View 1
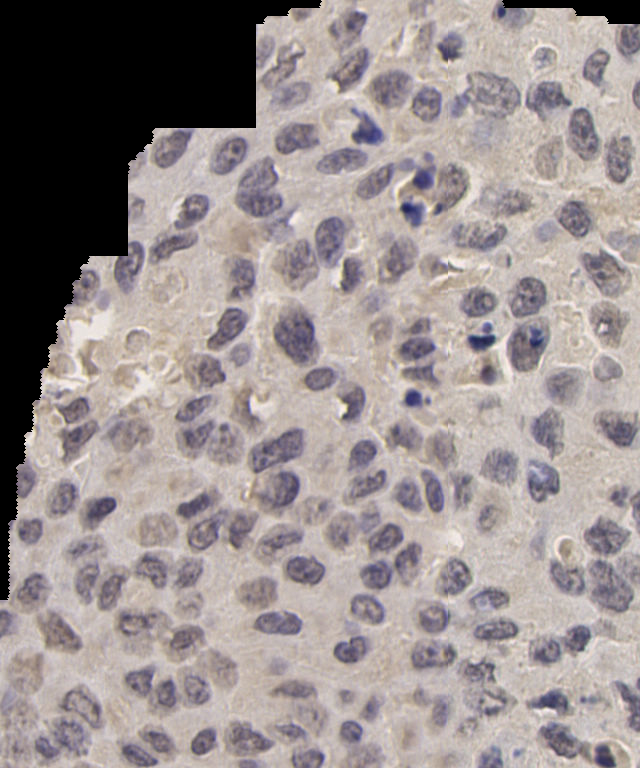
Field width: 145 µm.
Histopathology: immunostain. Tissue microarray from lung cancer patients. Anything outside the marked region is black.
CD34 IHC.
Tissue type: tumor cells.
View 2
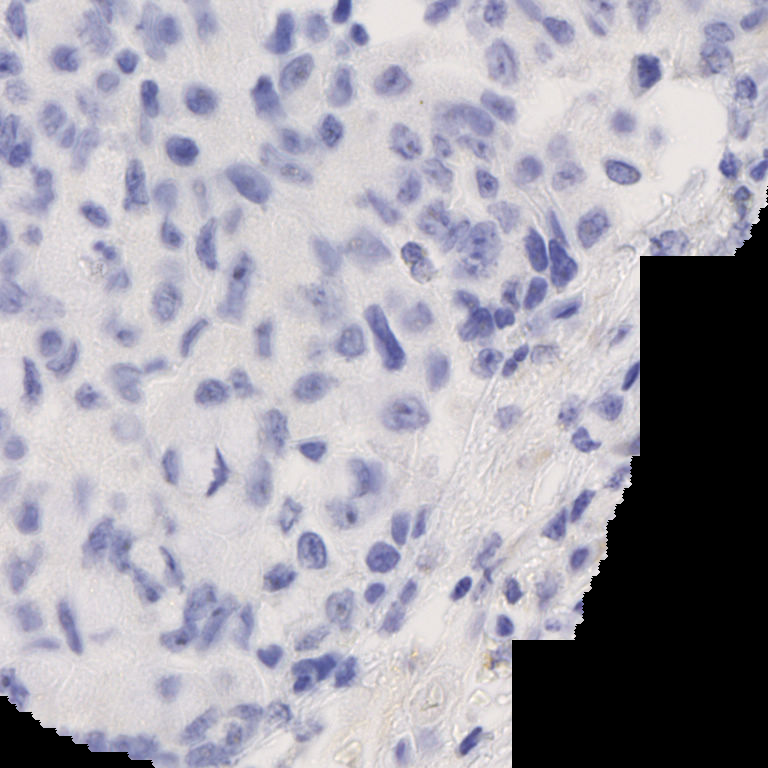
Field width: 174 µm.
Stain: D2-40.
The region was marked as tumor cells.
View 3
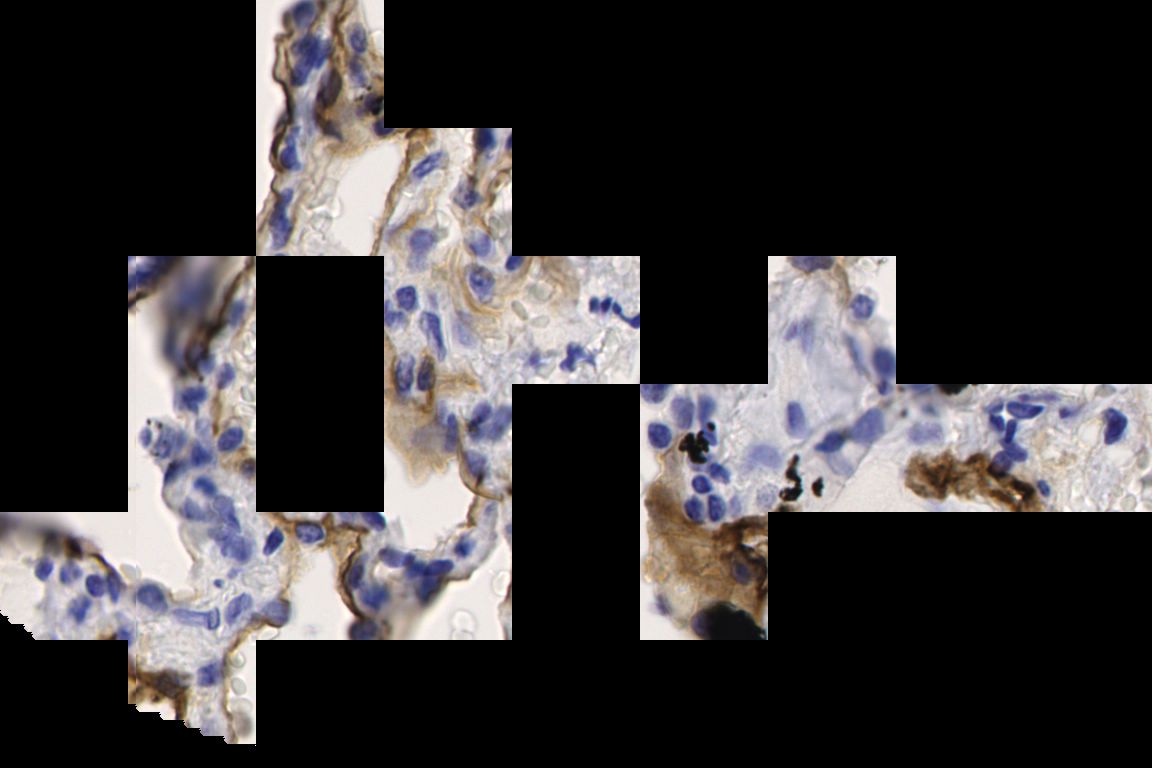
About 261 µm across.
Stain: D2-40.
This field shows alveolar tissue.
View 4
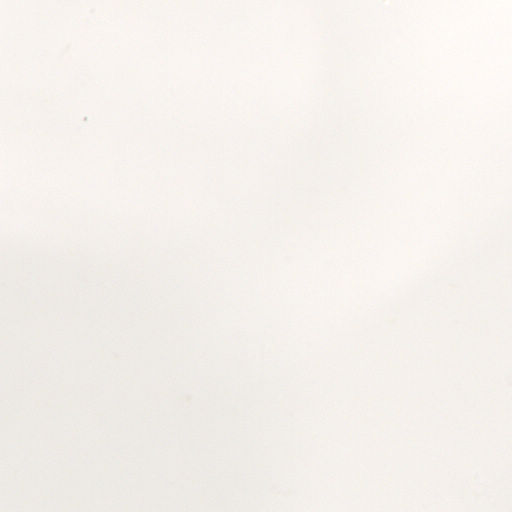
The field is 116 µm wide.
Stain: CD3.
Labeled "background".
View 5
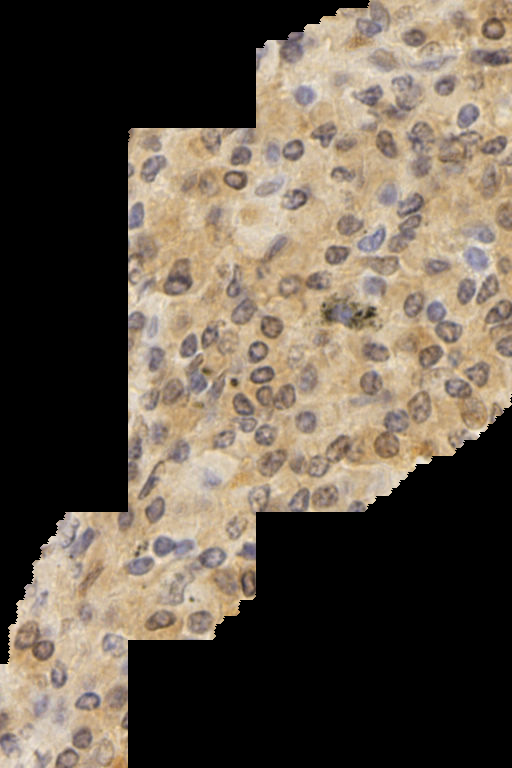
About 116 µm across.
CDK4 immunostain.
The region was marked as immune cells.